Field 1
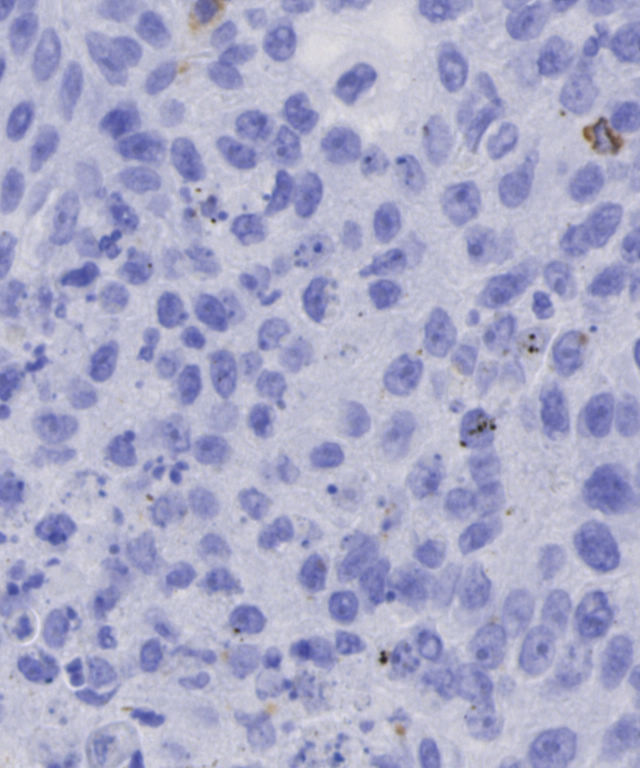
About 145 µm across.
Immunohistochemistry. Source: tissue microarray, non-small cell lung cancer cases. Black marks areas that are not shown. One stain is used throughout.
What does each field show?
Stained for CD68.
Tumor cells.
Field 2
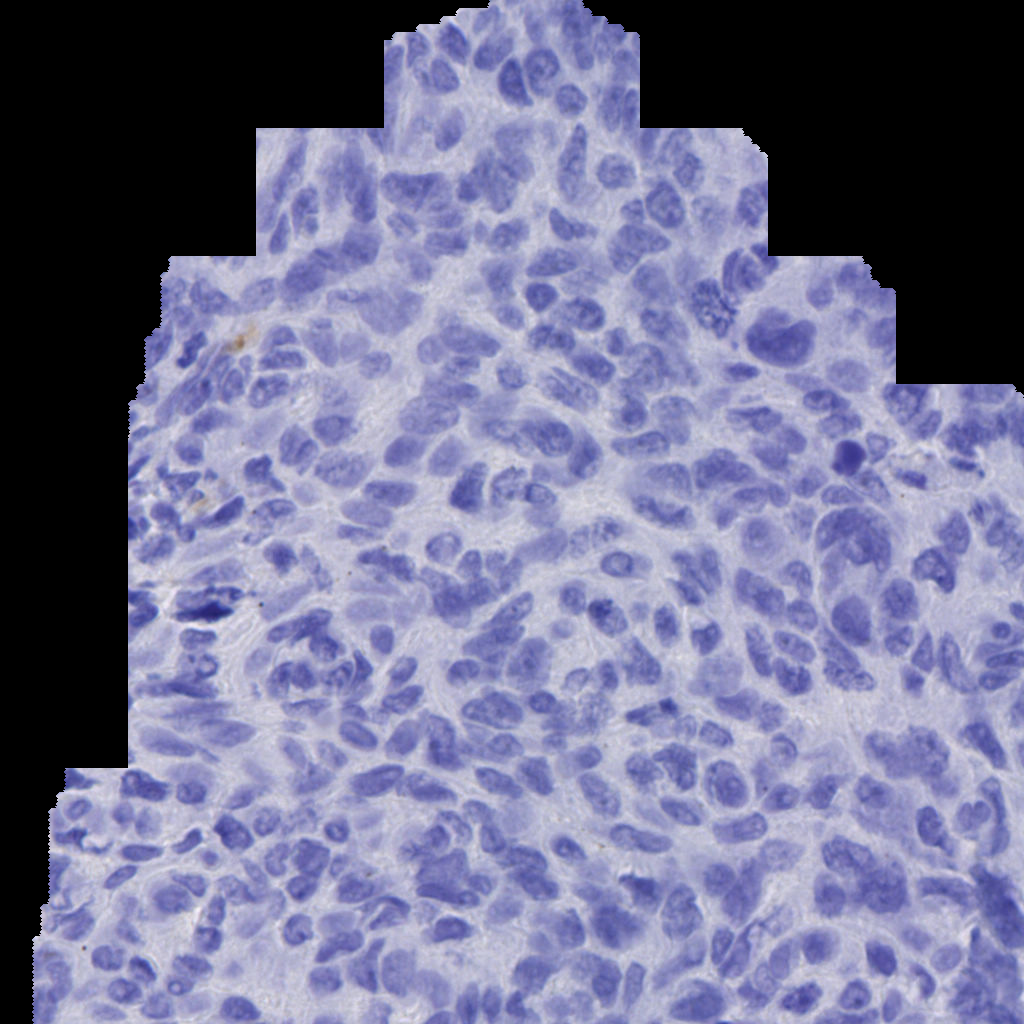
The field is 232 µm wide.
Tumor cells.
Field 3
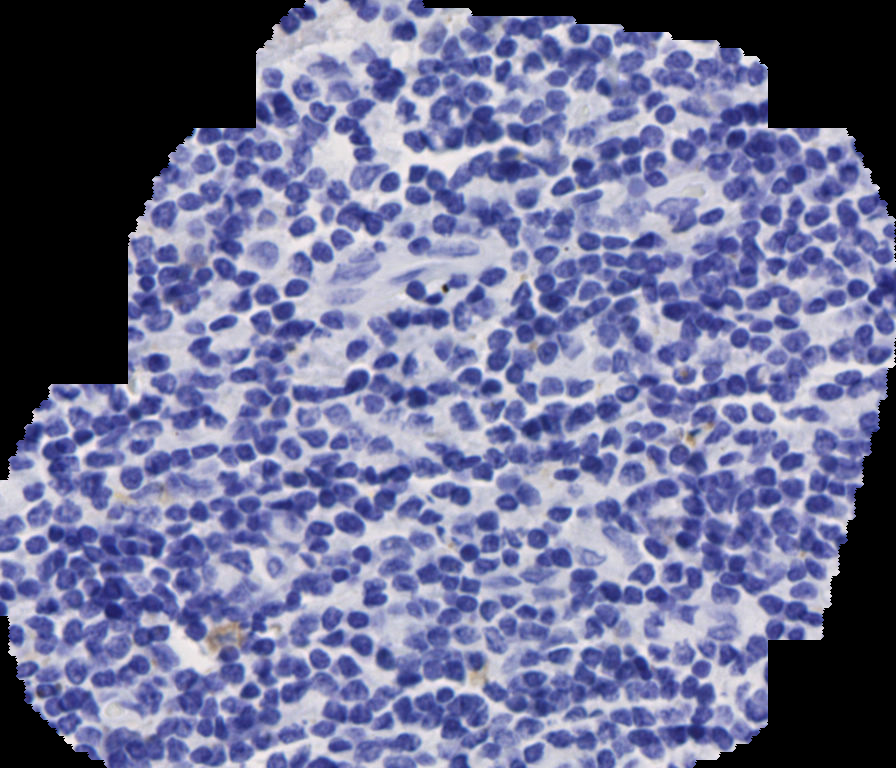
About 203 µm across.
Immune cells.
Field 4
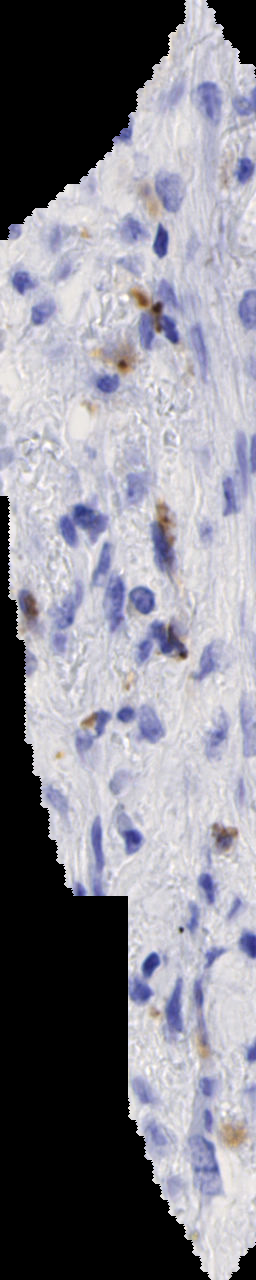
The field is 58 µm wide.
Stromal tissue.